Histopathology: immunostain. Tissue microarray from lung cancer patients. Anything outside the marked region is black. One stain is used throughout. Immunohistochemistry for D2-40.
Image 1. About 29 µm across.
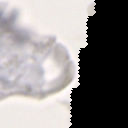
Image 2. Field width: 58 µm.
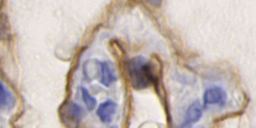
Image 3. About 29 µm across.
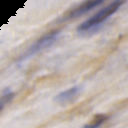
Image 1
The region was marked as alveoli.
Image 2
The field consists mainly of alveoli.
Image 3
Tissue type: stroma.